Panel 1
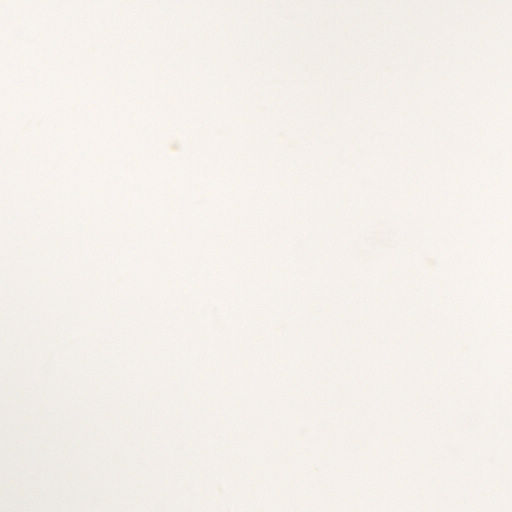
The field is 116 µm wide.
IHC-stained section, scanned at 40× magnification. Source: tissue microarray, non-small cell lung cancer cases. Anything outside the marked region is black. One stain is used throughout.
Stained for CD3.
Labeled "background".
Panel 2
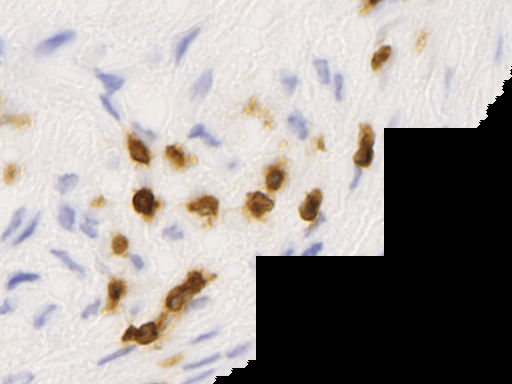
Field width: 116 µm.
Tissue type: stromal tissue.
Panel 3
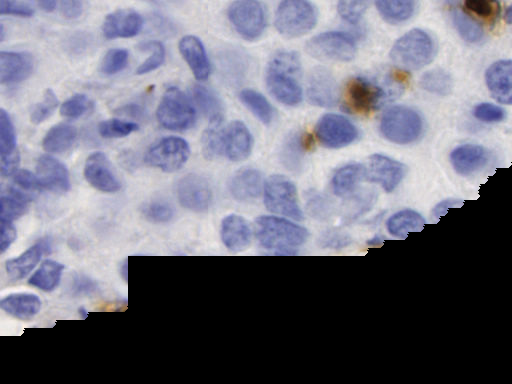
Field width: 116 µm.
Tissue type: tumor.